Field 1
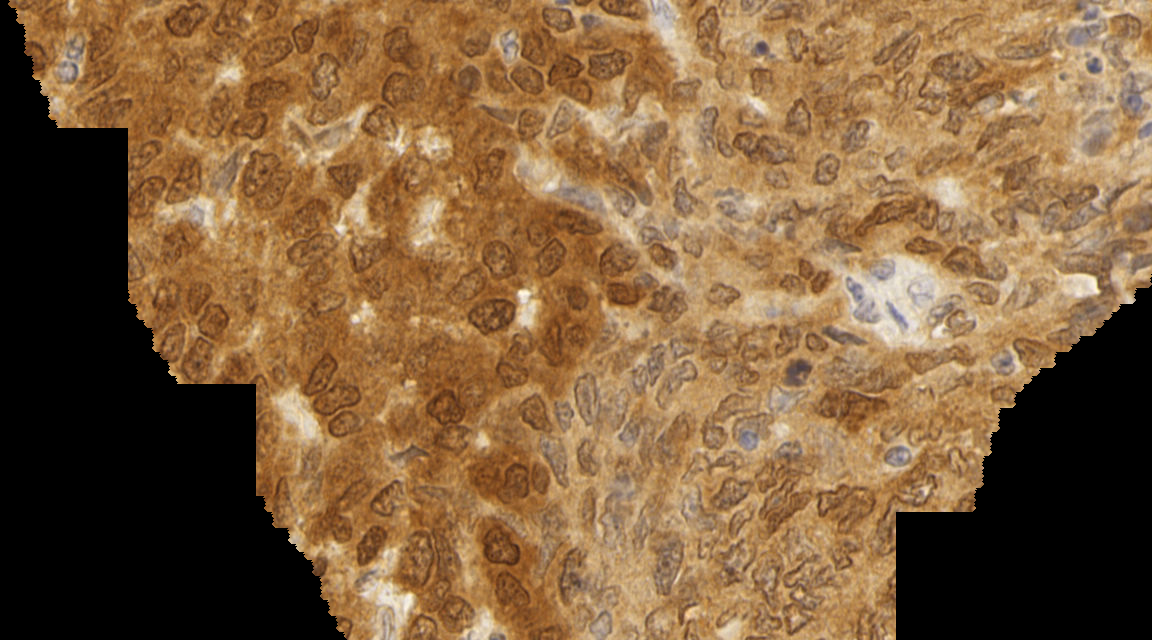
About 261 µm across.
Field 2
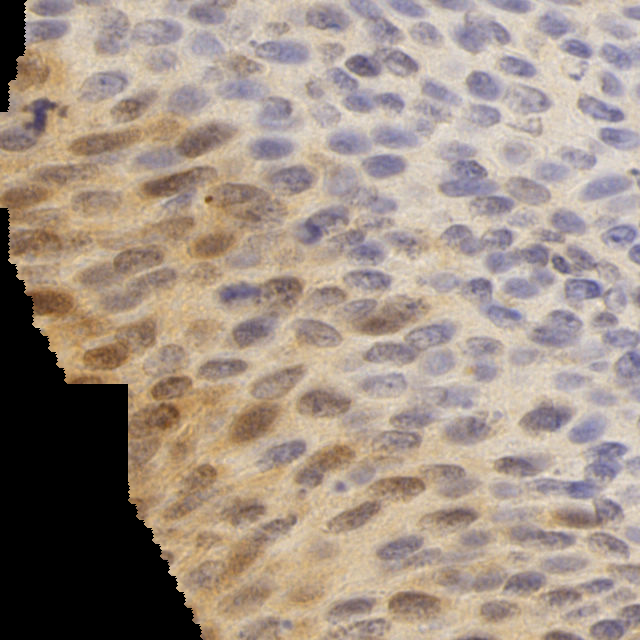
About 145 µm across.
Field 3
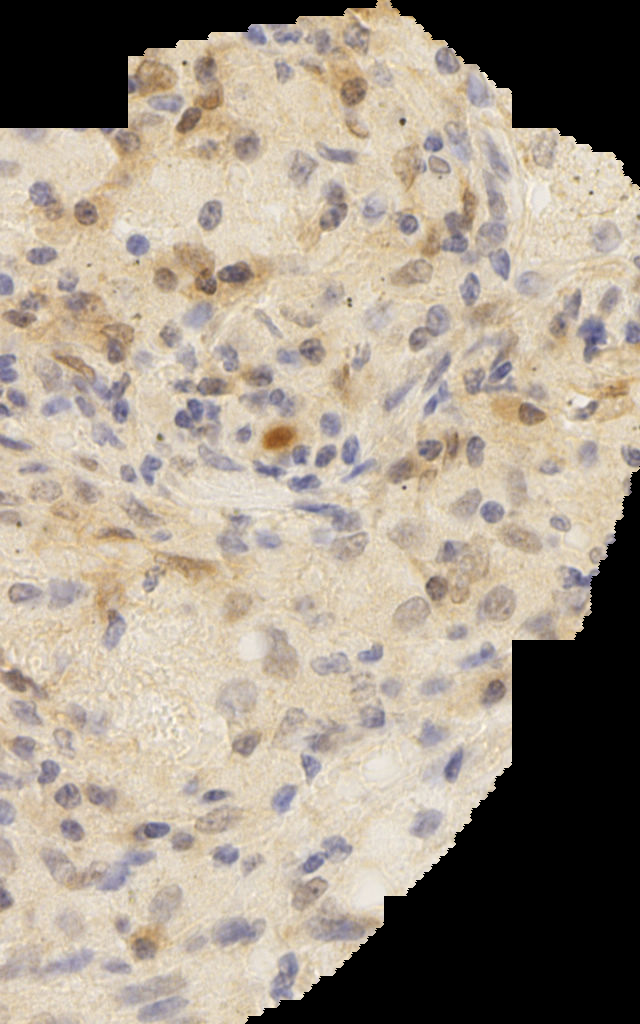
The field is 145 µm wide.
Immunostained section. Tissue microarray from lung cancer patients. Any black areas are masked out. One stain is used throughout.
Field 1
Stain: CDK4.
The field consists mainly of tumor.
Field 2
Tumor.
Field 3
This field shows stroma.